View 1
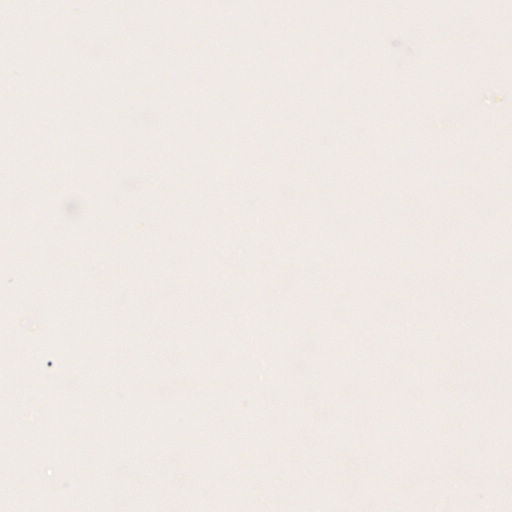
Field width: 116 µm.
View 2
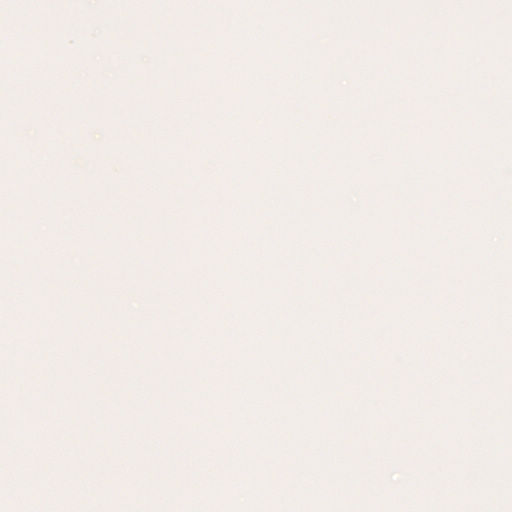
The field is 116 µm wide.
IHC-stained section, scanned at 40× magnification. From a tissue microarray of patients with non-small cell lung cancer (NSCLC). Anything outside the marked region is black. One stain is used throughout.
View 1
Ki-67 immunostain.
Tissue type: background.
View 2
Background.